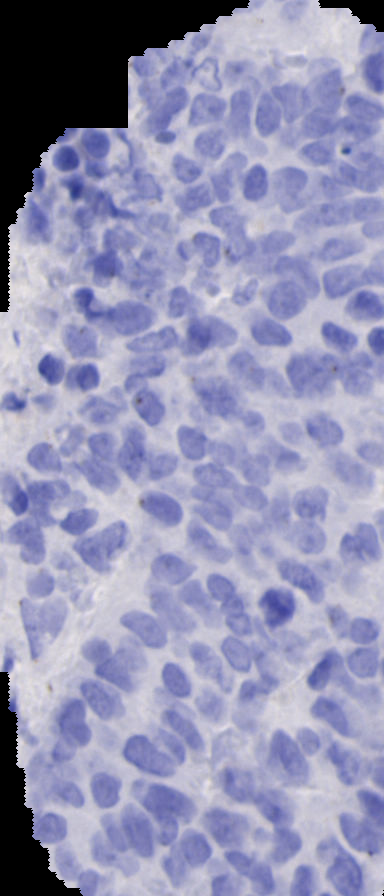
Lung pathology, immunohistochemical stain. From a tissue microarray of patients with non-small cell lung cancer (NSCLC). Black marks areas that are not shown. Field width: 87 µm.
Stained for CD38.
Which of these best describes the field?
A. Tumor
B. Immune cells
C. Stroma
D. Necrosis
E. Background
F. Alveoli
A. Tumor